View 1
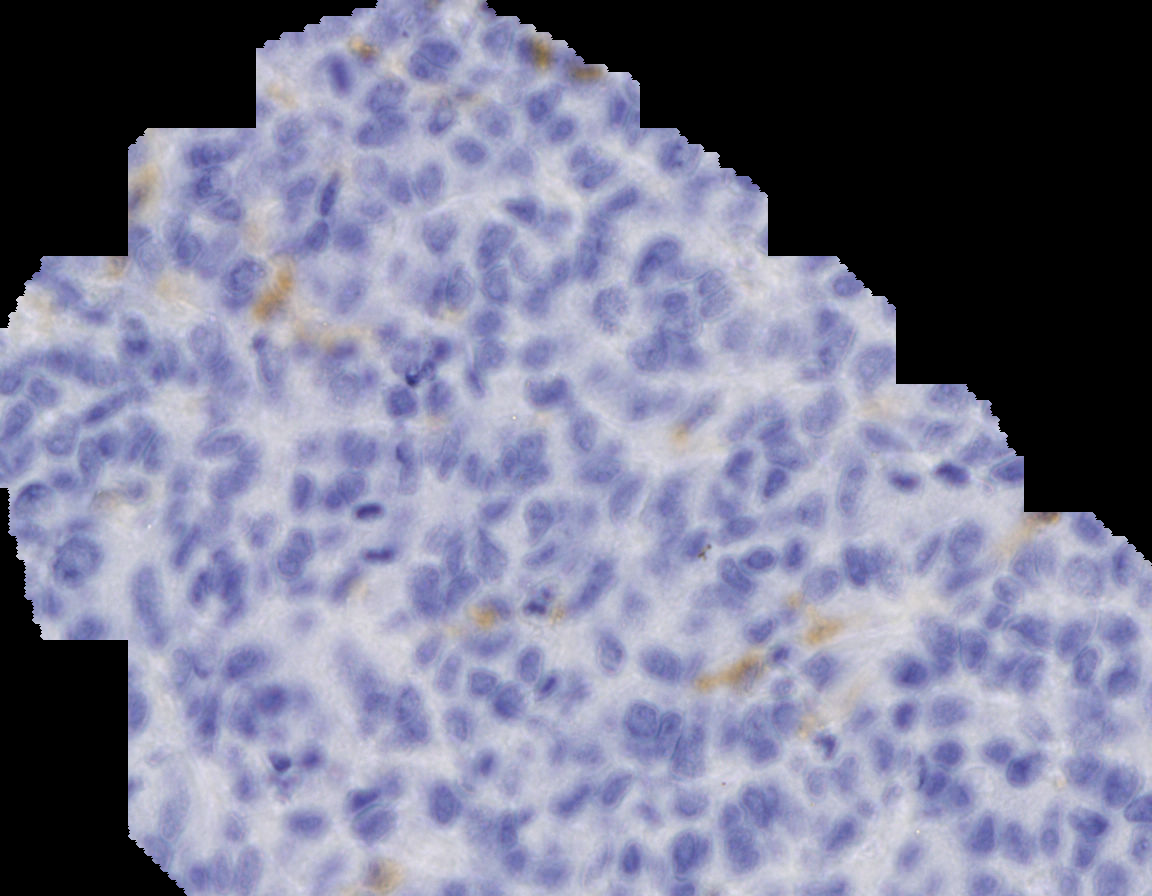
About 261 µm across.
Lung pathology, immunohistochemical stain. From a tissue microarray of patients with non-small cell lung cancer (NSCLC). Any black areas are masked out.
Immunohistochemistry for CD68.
This field shows tumor tissue.
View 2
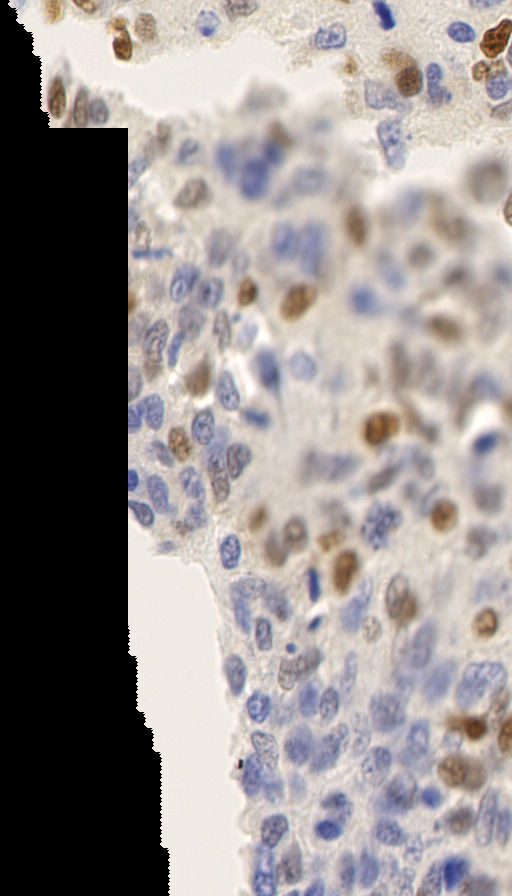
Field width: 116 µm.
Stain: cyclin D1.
The field consists mainly of tumor tissue.
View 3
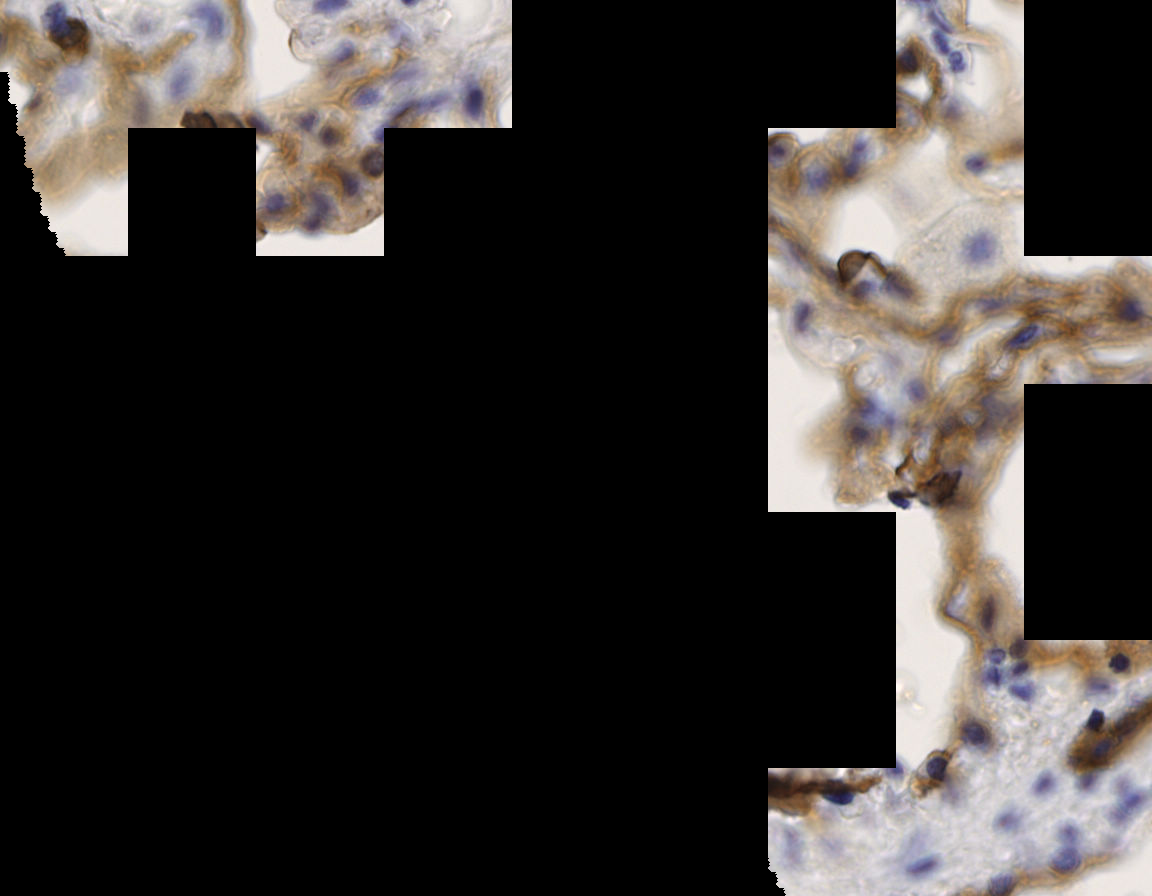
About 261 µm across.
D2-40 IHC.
Tissue type: alveoli.